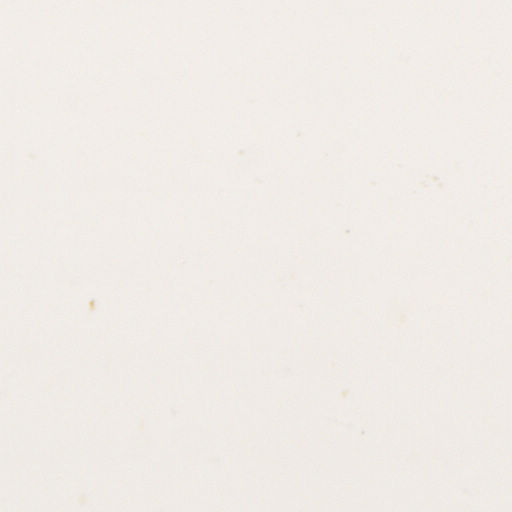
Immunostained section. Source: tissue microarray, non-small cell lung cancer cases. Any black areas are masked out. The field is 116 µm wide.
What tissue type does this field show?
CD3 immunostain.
Background.